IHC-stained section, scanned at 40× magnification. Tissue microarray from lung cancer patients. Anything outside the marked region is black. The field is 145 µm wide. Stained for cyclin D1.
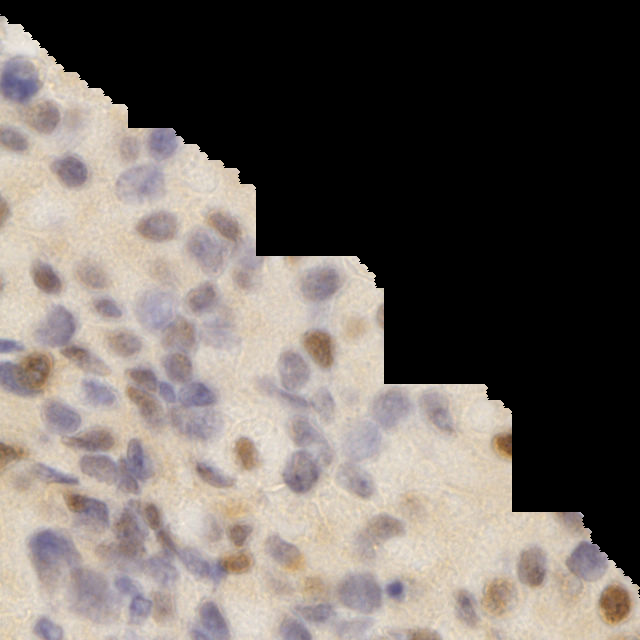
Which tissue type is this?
Tumor tissue.